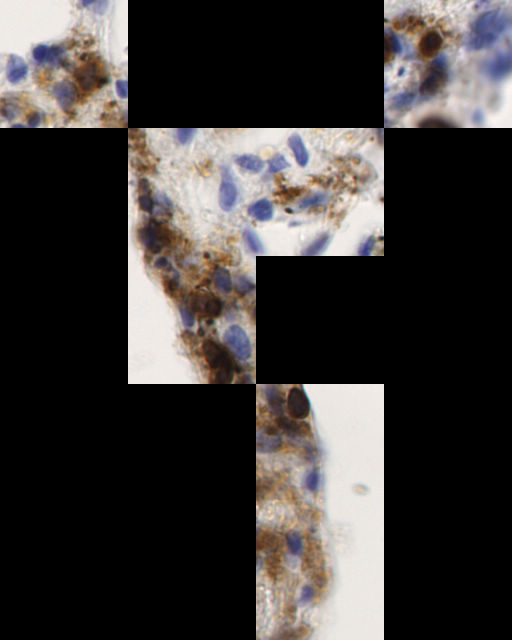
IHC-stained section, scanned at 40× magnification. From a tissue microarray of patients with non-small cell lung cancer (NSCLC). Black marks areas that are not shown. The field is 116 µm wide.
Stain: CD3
Tissue: alveoli